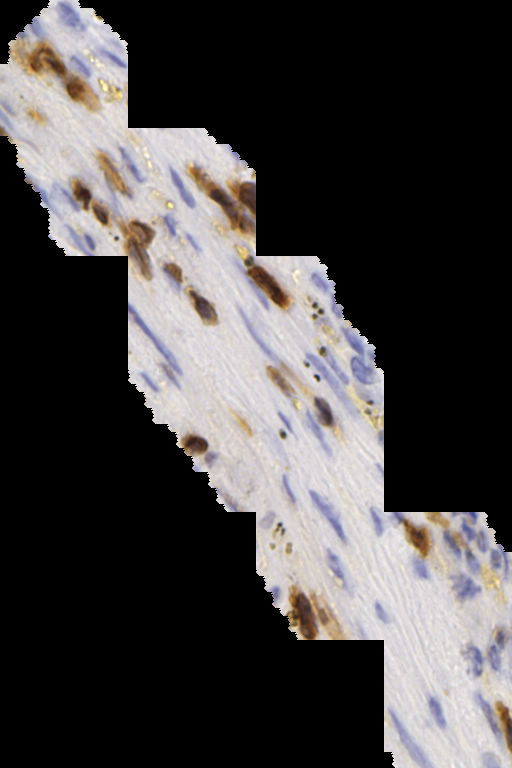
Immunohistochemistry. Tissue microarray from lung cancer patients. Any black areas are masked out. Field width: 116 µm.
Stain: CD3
Tissue: stroma